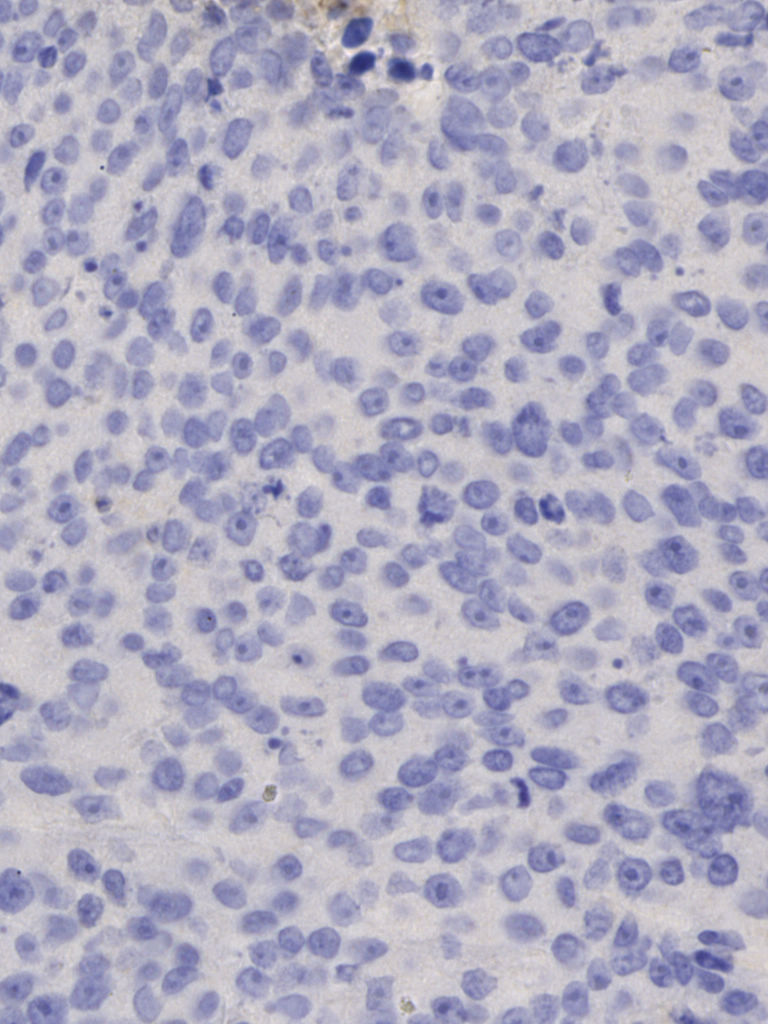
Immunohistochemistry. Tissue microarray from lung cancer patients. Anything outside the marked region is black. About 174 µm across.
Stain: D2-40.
{"tissue": "tumor"}